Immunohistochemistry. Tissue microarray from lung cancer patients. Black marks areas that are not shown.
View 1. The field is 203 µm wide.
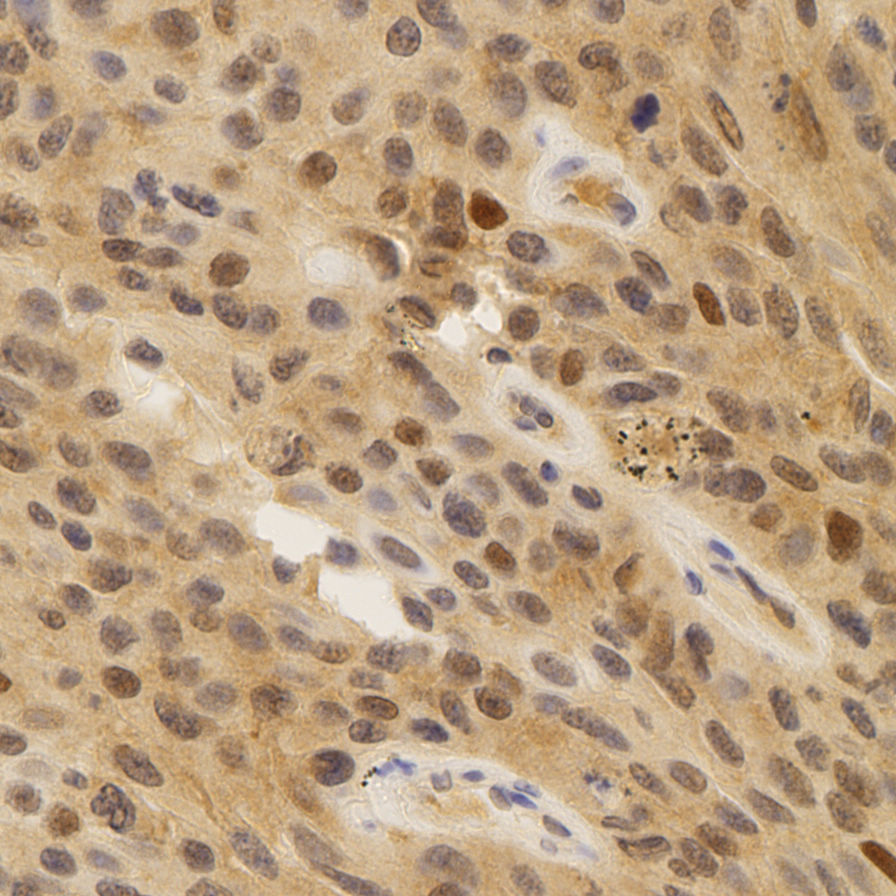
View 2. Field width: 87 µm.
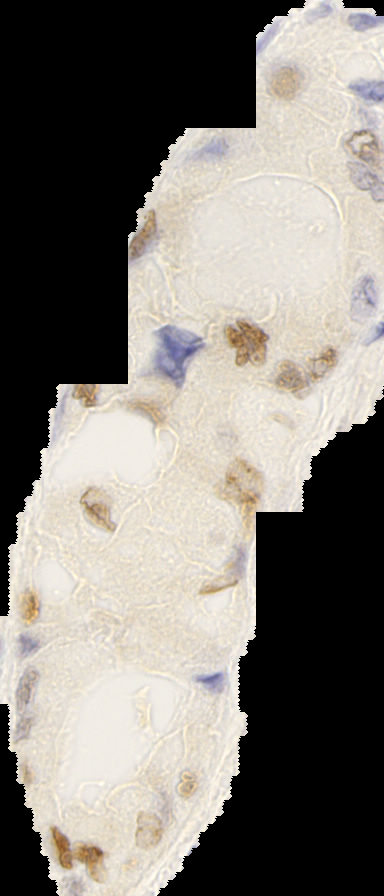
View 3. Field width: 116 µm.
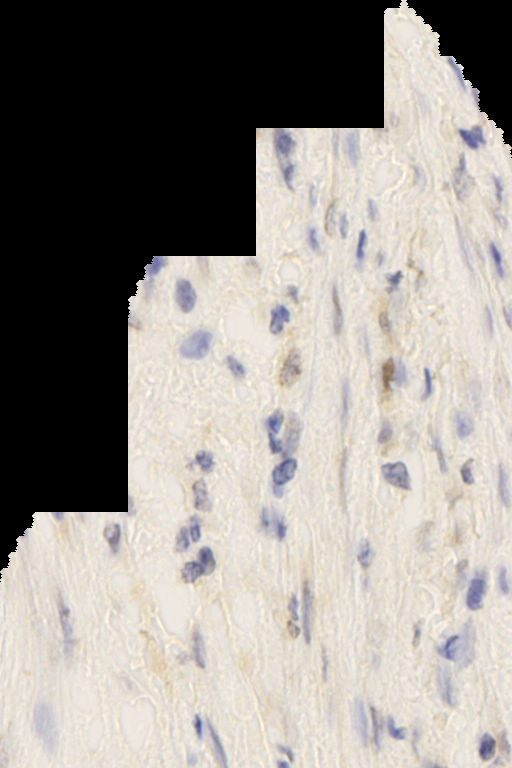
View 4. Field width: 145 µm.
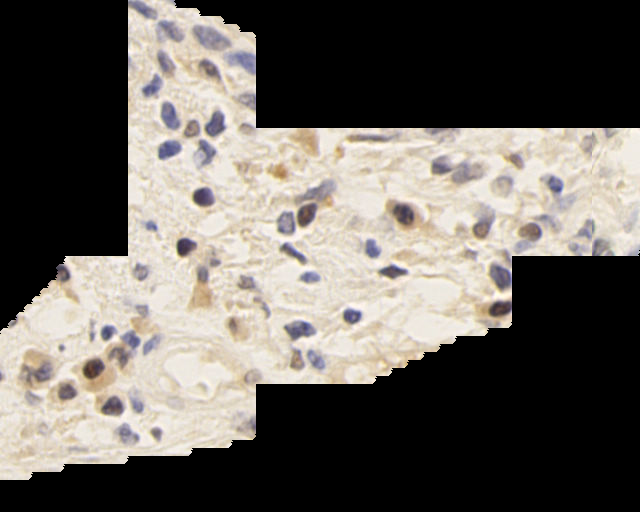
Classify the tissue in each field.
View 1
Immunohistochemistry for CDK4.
Tumor cells.
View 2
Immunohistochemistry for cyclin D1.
Tumor cells.
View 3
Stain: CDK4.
Stroma.
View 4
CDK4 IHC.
Stroma.